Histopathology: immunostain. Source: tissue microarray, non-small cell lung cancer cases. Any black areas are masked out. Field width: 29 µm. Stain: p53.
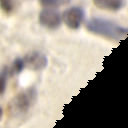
Alveolar tissue.